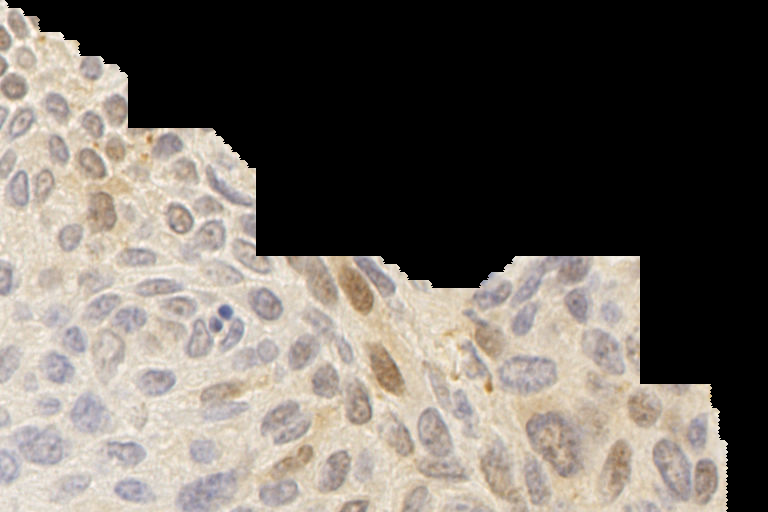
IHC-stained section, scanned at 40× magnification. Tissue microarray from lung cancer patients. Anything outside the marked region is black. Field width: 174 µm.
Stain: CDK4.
The region was marked as tumor cells.